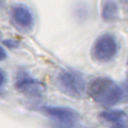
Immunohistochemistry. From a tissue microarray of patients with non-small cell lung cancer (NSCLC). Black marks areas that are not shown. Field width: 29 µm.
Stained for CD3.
The region was marked as alveoli.